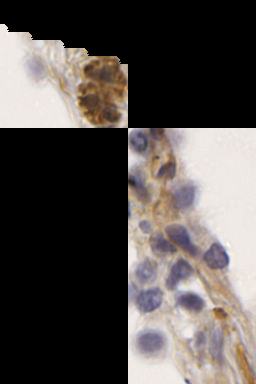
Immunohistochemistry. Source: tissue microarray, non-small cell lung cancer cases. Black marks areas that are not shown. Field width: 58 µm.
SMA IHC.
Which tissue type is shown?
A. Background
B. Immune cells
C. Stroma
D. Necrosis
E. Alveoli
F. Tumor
E. Alveoli